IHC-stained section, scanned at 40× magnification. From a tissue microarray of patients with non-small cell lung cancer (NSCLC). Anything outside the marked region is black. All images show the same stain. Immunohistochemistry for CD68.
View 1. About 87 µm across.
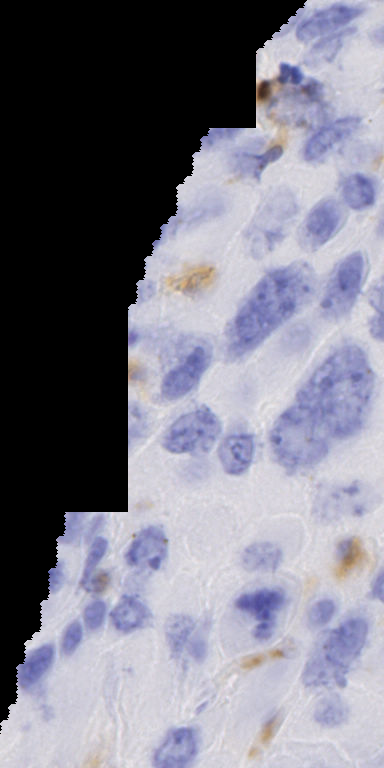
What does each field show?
Tumor.
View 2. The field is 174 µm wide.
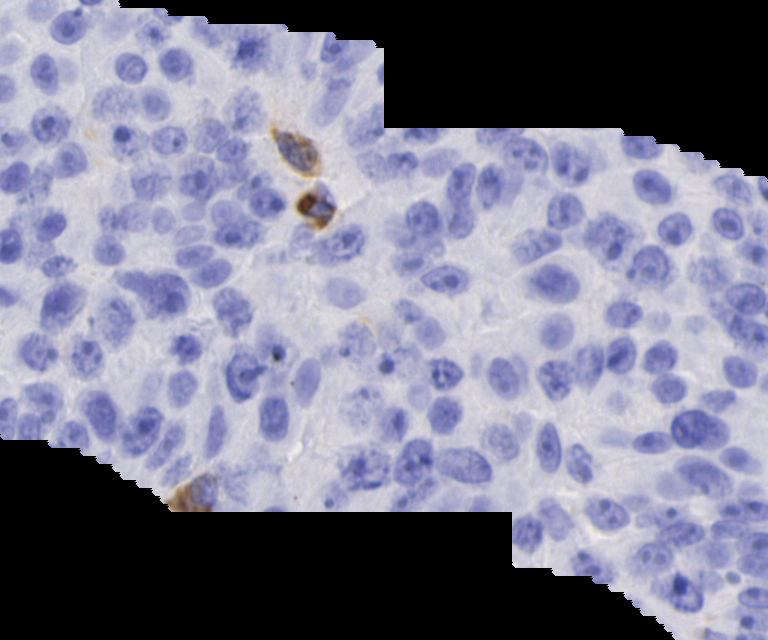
Tumor.
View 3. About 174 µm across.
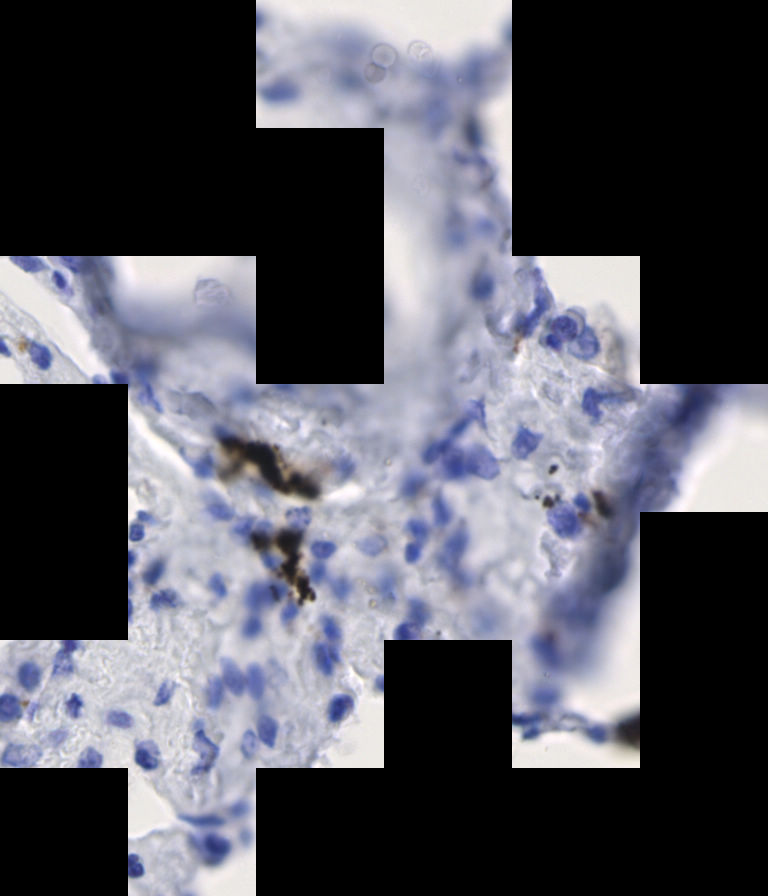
Alveolar tissue.